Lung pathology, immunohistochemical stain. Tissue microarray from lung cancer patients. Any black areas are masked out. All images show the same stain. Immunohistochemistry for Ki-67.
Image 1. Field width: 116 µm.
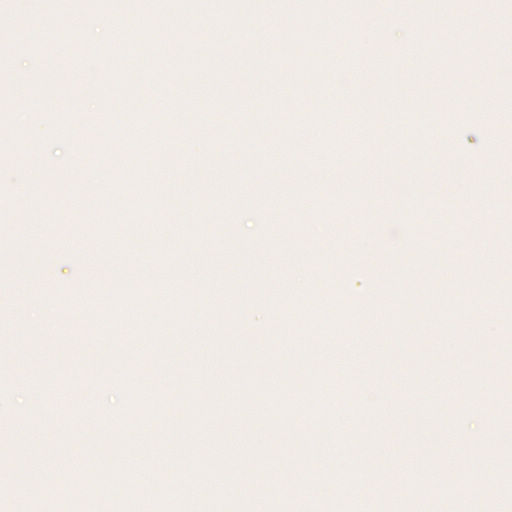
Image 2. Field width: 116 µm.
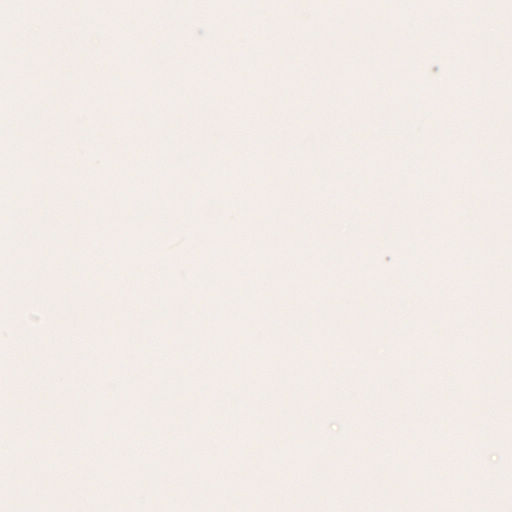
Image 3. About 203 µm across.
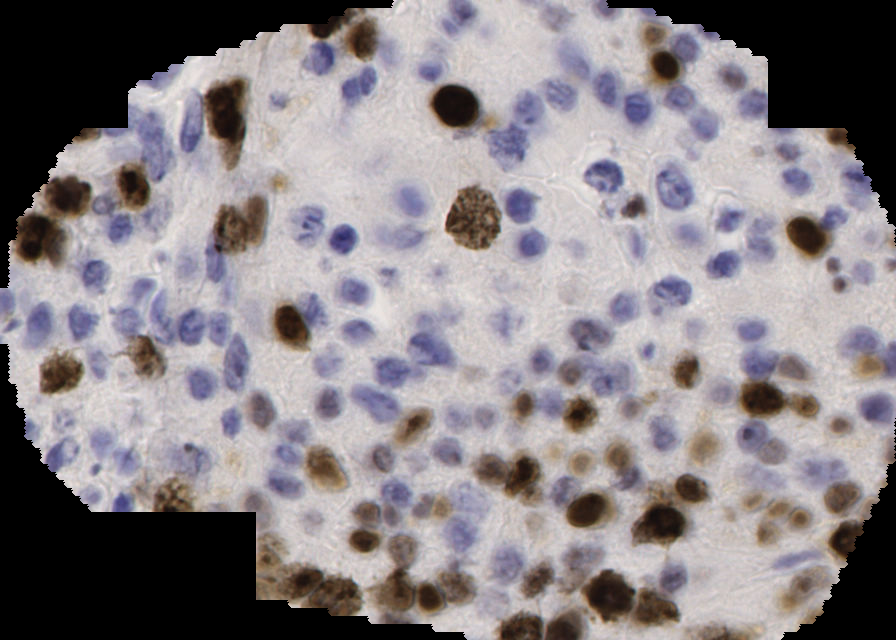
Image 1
{"tissue": "background"}
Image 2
{"tissue": "background"}
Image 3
{"tissue": "tumor"}